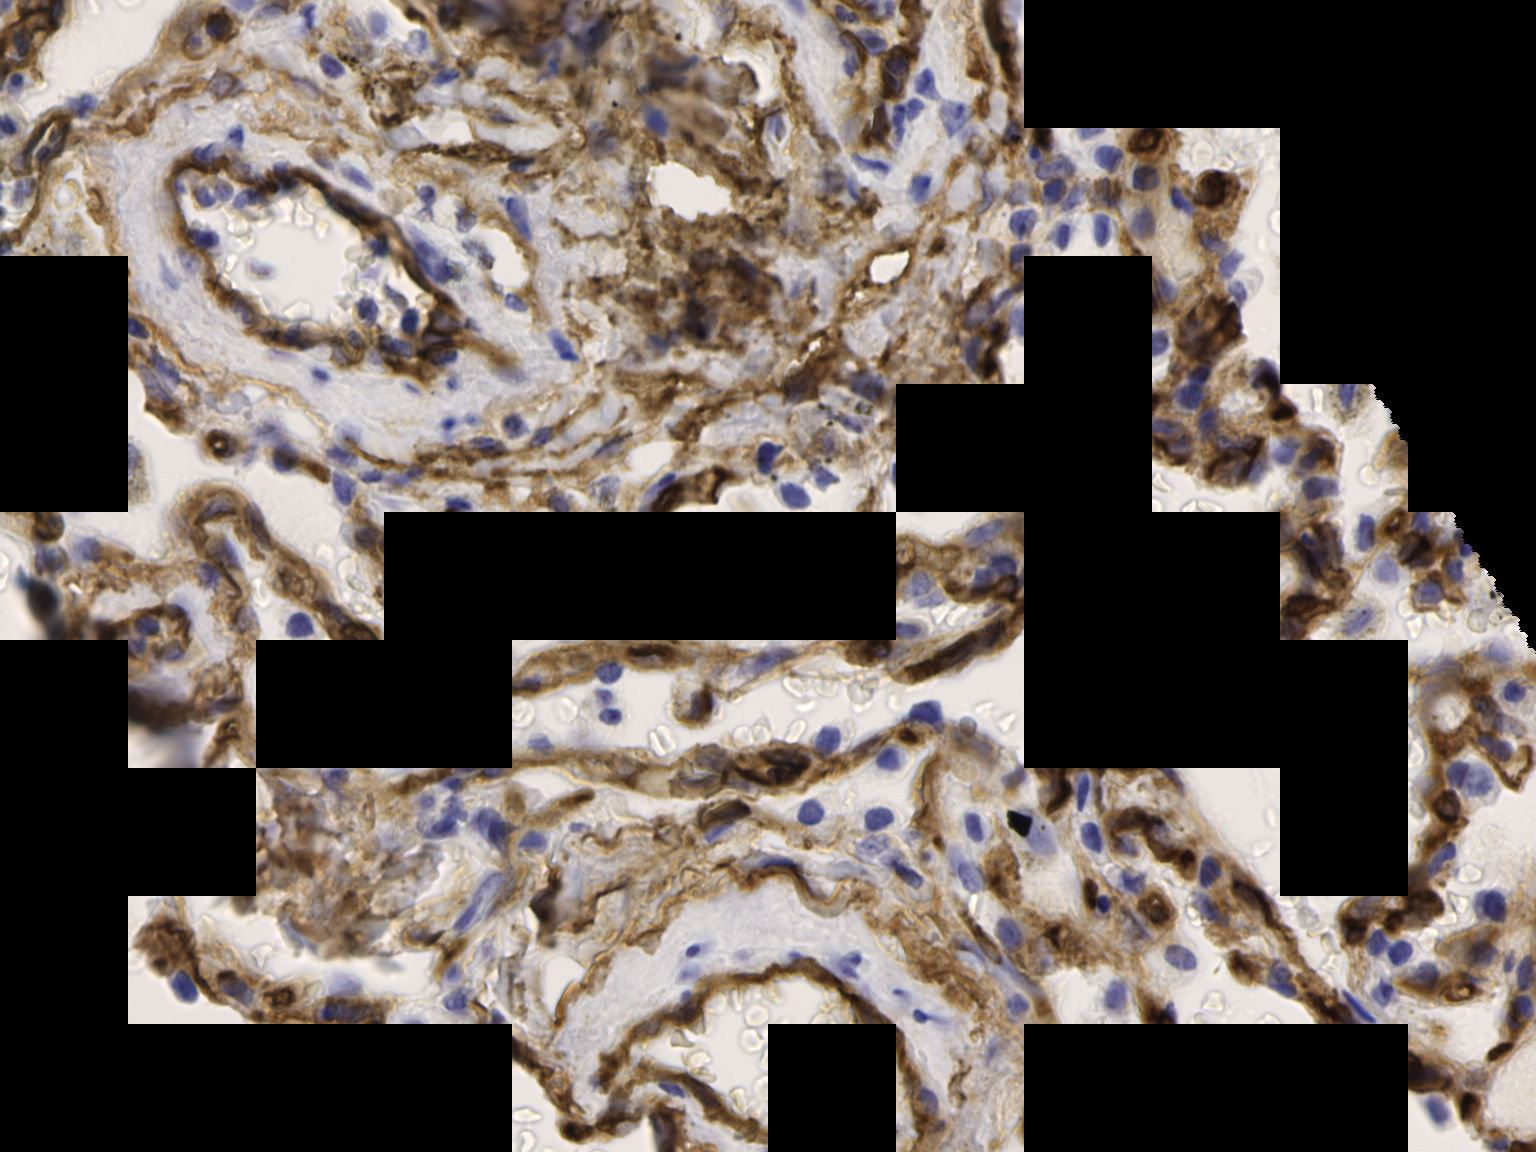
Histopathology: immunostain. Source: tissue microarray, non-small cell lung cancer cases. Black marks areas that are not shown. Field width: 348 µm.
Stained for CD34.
Tissue type: alveolar tissue.